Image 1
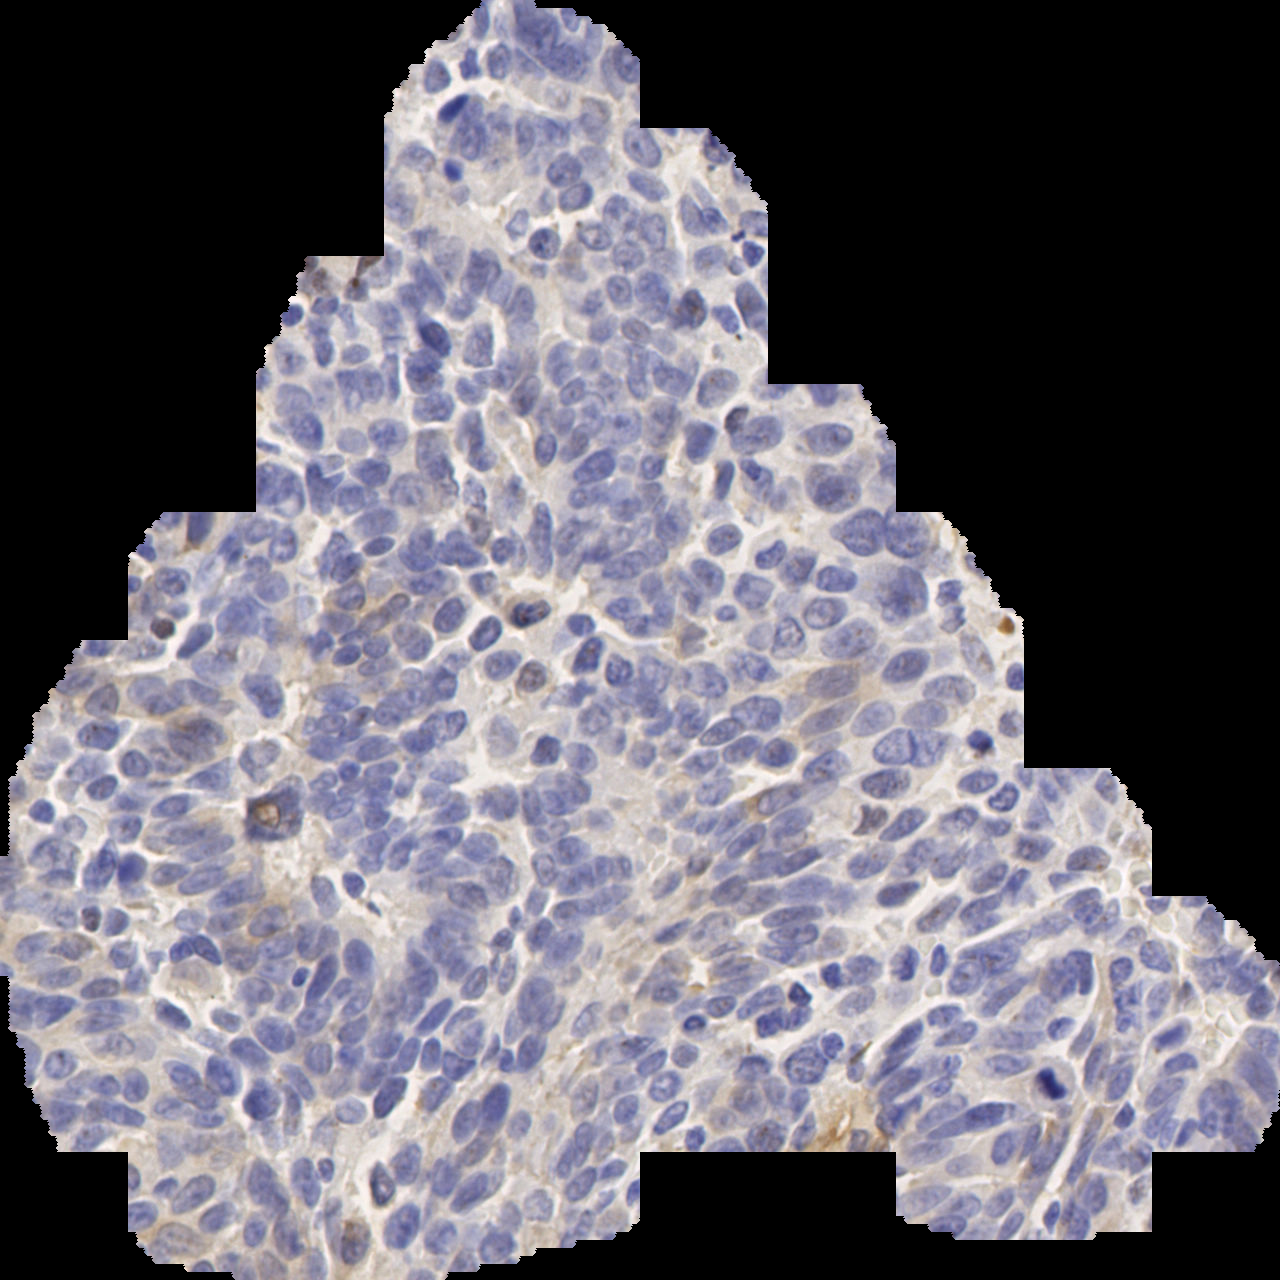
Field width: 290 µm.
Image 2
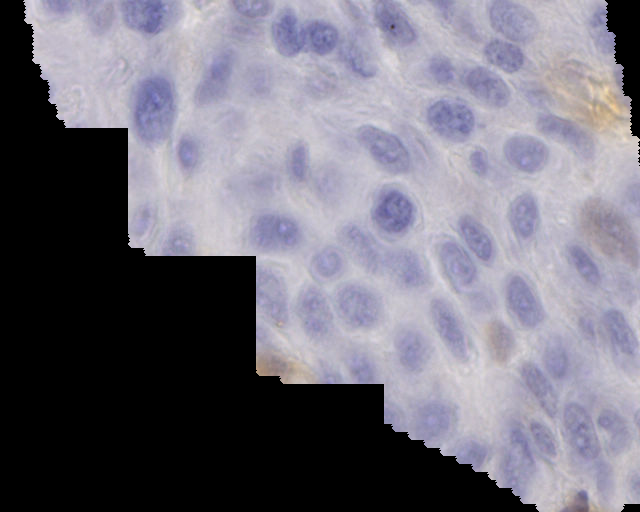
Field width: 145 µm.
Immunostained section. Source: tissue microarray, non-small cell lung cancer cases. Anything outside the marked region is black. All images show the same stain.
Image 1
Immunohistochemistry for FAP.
The field consists mainly of tumor tissue.
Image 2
Tumor tissue.